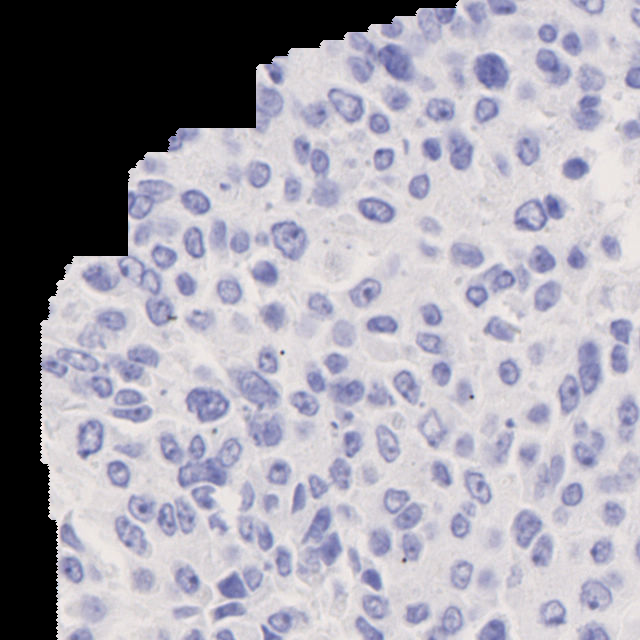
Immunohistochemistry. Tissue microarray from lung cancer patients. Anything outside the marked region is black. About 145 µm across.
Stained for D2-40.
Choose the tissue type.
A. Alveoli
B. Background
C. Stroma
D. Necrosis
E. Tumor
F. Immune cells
E. Tumor